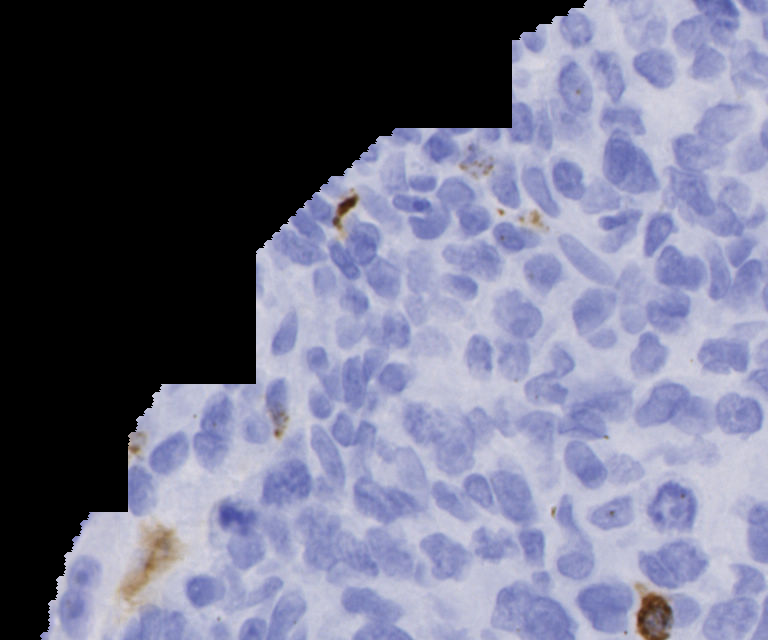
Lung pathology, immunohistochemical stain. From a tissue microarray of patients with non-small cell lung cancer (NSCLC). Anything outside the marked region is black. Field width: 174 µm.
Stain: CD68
Tissue: tumor